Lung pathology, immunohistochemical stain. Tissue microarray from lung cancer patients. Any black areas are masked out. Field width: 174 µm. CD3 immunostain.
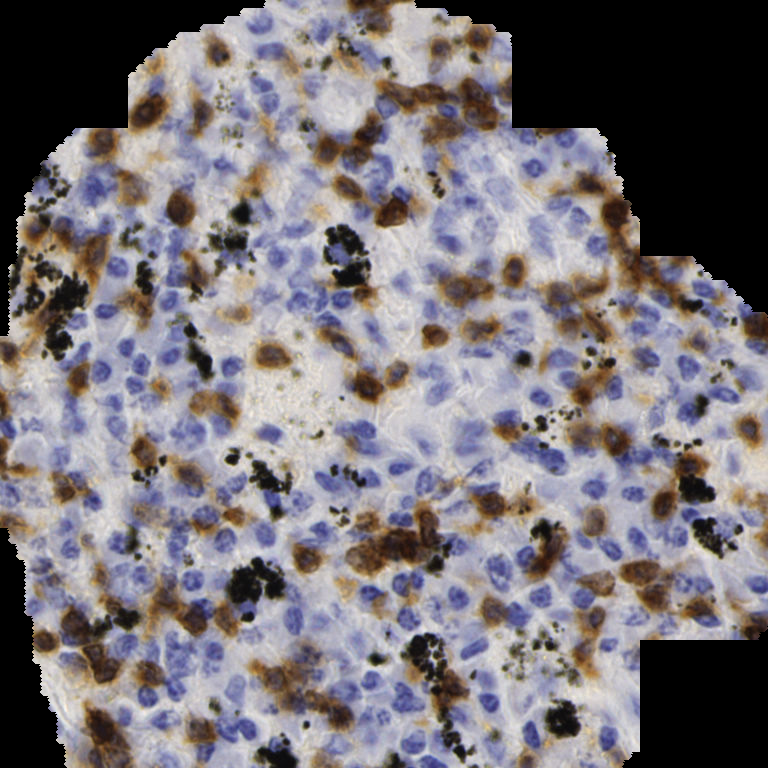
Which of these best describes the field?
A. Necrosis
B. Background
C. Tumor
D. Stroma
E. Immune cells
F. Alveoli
E. Immune cells